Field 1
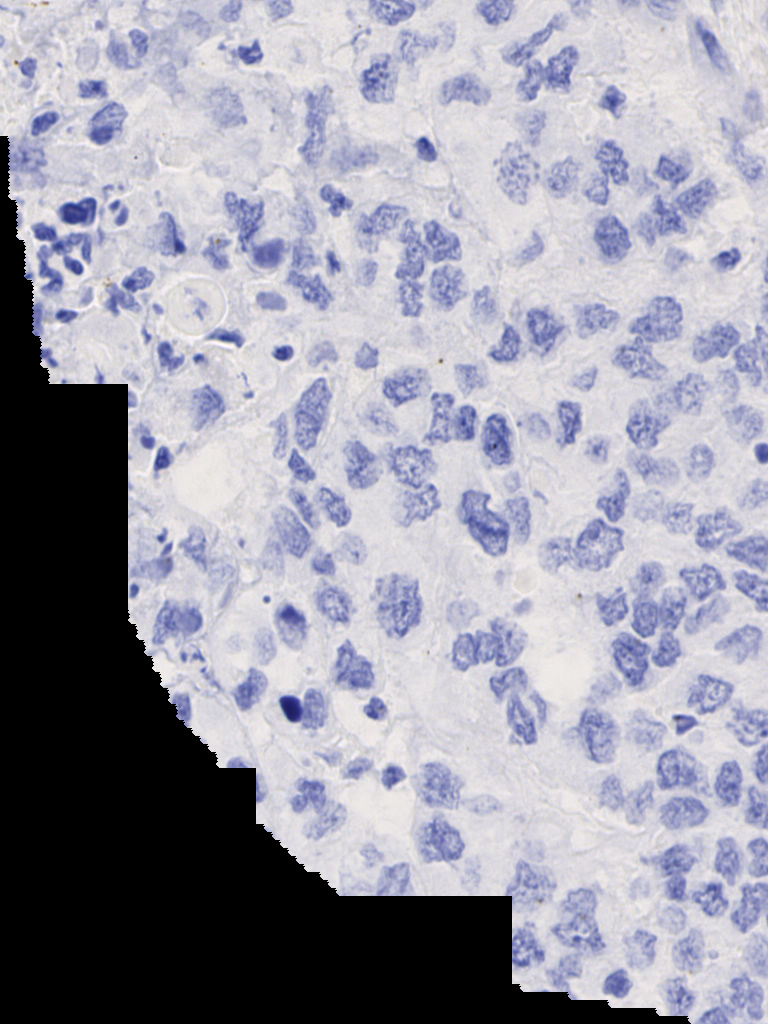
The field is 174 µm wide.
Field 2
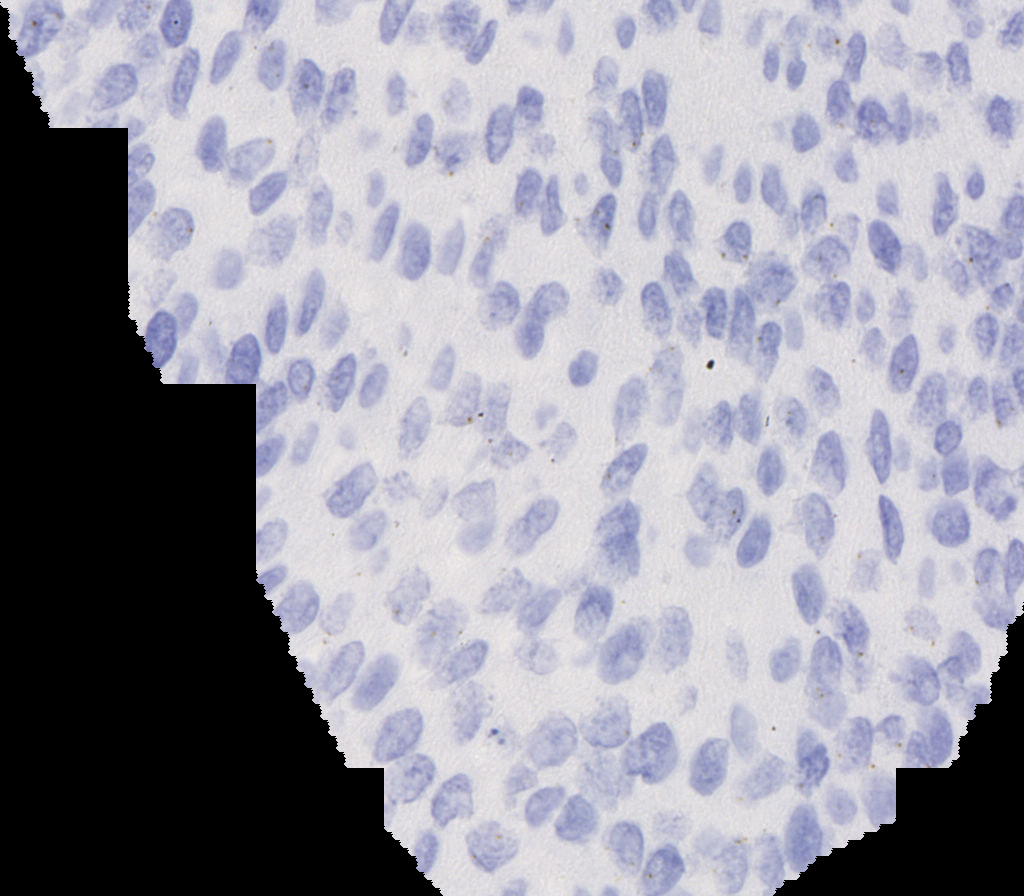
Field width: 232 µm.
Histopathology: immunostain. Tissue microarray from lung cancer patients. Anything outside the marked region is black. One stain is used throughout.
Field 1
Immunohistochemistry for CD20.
Predominantly tumor tissue.
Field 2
Tissue type: tumor tissue.